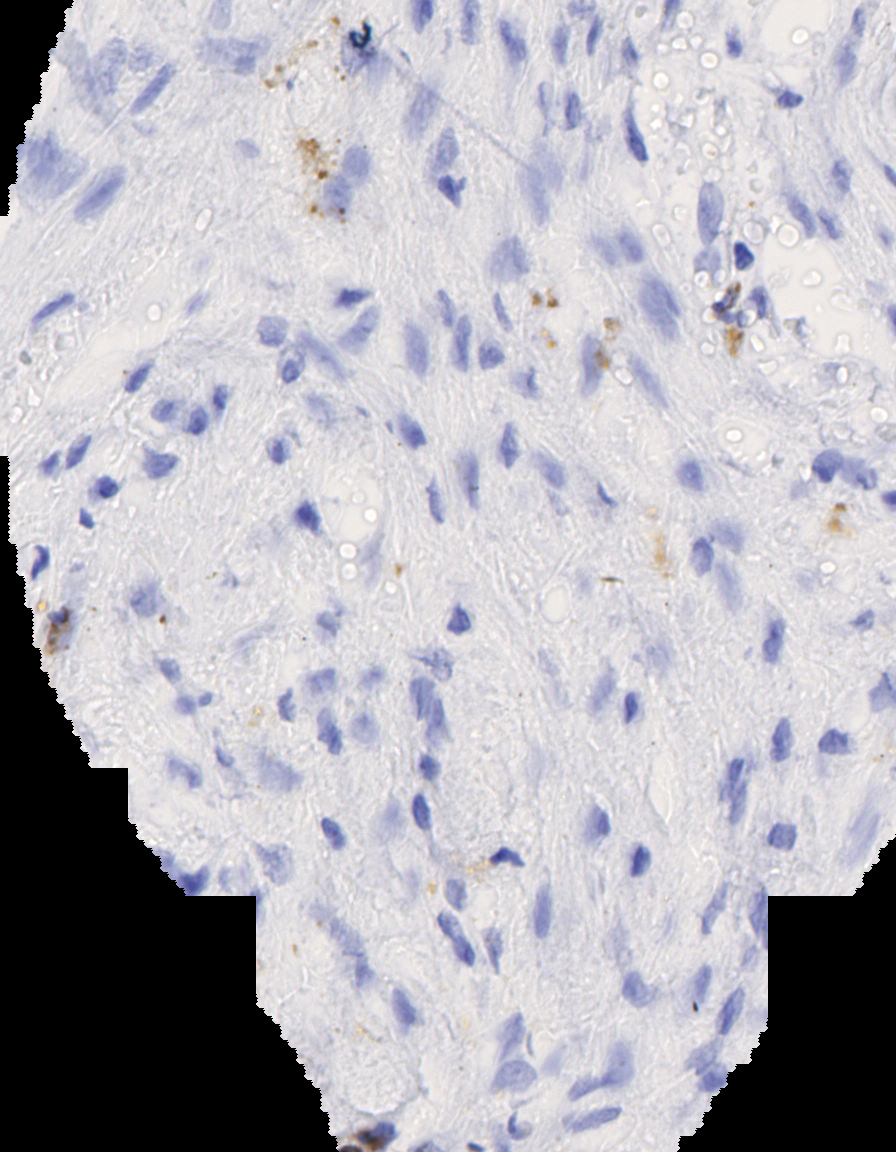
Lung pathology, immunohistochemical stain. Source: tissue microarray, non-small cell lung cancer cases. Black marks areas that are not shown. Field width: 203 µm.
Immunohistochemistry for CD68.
Tissue type: stroma.